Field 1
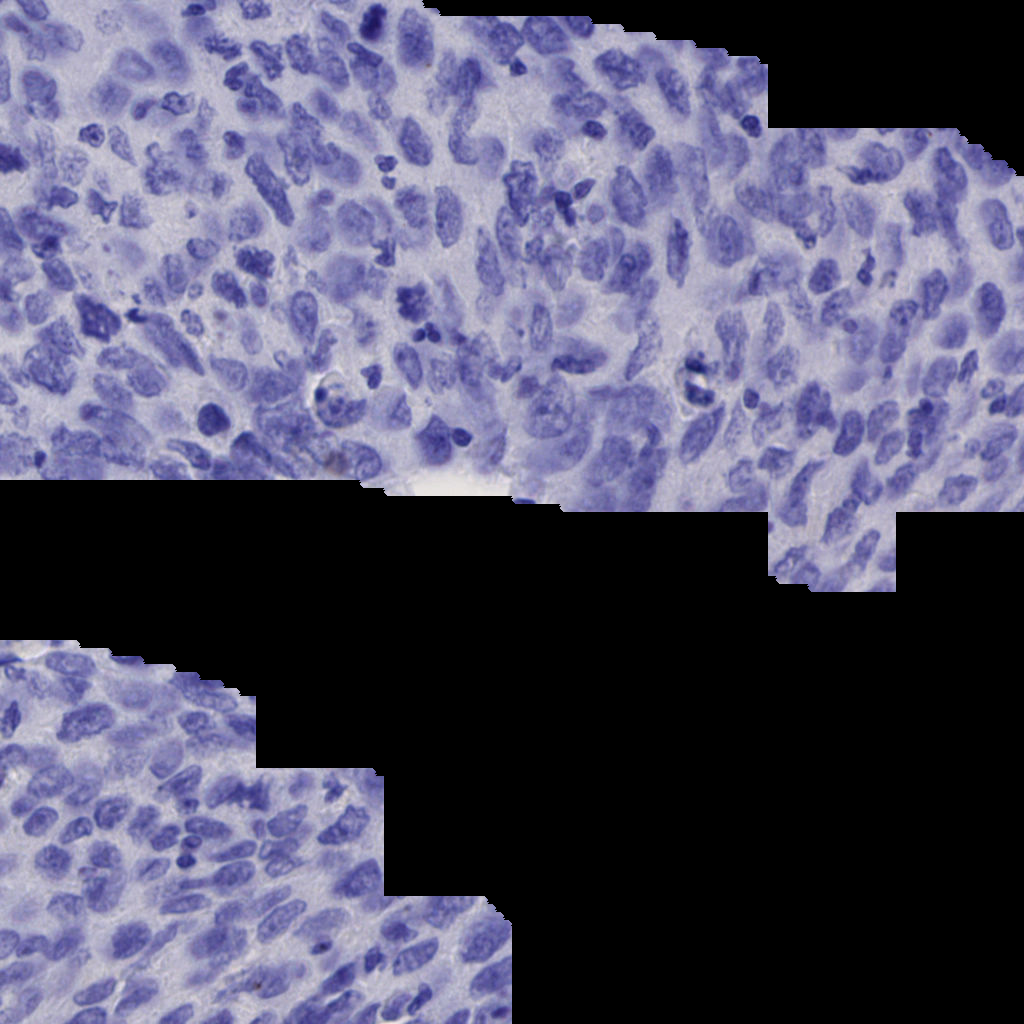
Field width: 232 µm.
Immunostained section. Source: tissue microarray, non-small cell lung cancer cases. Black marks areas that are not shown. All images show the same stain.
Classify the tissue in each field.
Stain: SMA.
Tumor cells.
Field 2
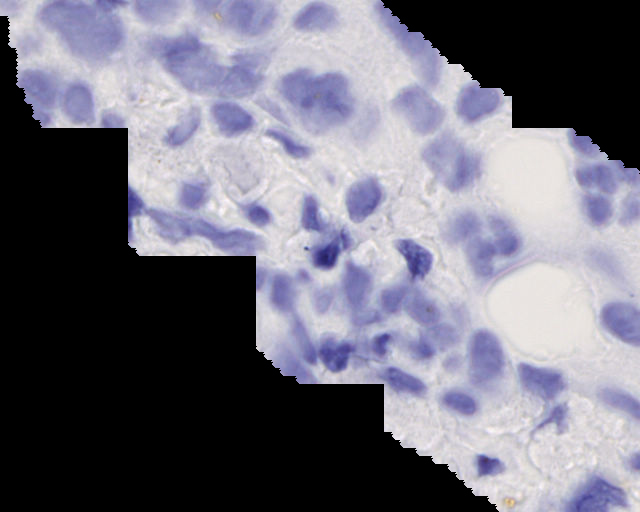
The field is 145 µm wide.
Tumor cells.
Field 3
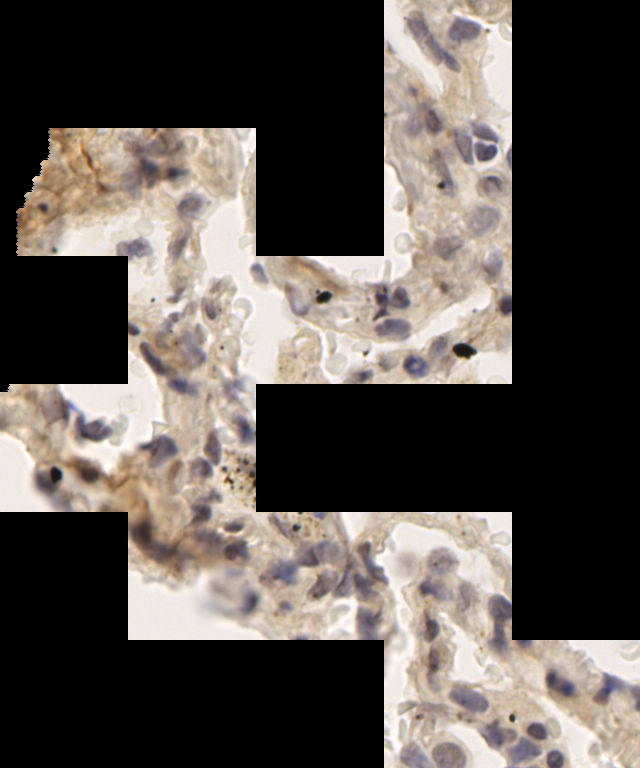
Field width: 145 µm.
Alveolar tissue.